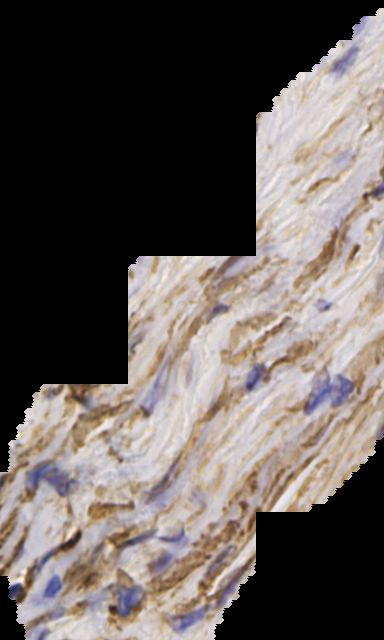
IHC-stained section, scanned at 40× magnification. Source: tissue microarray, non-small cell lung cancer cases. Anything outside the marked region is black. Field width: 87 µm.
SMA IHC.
This field shows stroma.